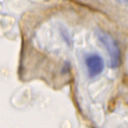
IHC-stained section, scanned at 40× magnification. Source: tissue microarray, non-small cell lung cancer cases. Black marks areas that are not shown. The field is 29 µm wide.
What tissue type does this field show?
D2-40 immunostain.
Alveoli.